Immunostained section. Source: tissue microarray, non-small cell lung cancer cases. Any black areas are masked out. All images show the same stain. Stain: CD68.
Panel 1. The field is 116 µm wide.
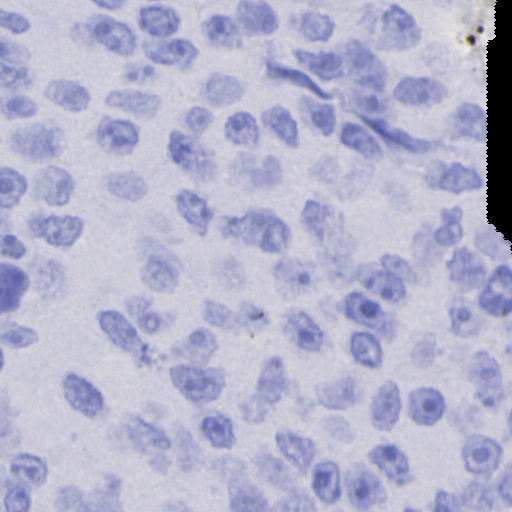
This field shows tumor tissue.
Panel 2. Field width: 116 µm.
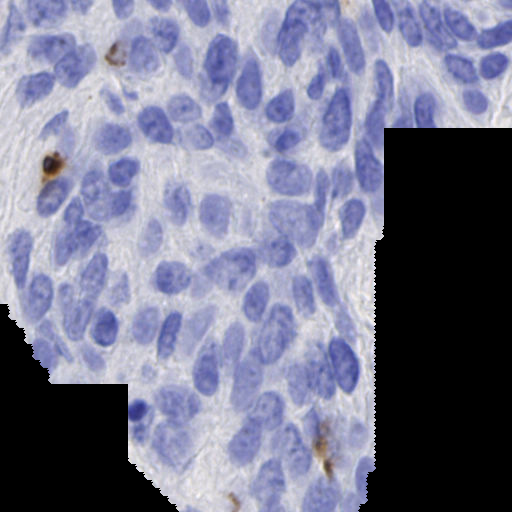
The region was marked as tumor tissue.
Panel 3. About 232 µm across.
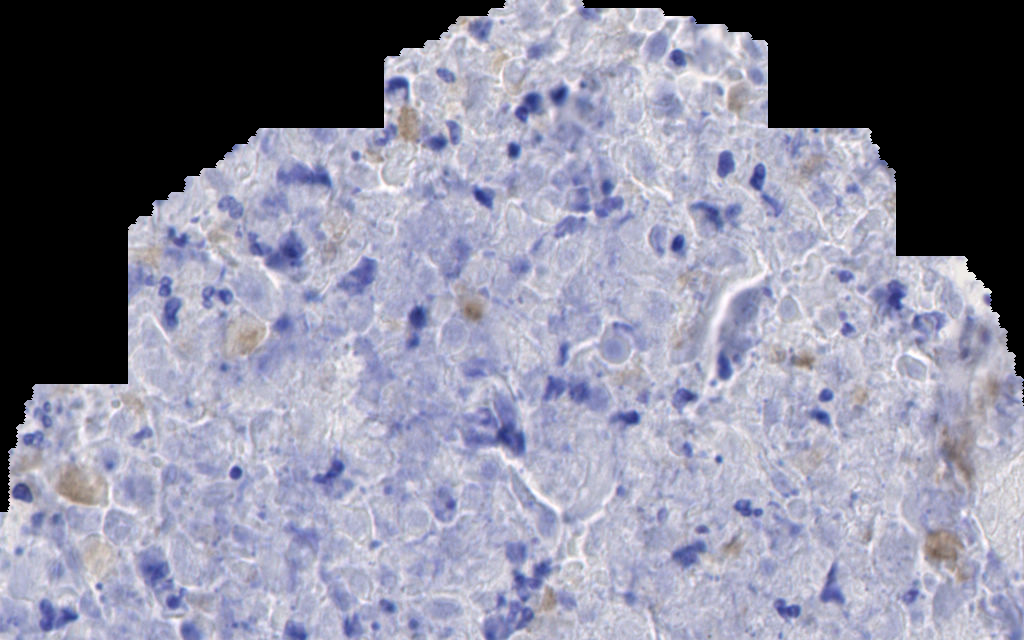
The region was marked as necrotic tissue.